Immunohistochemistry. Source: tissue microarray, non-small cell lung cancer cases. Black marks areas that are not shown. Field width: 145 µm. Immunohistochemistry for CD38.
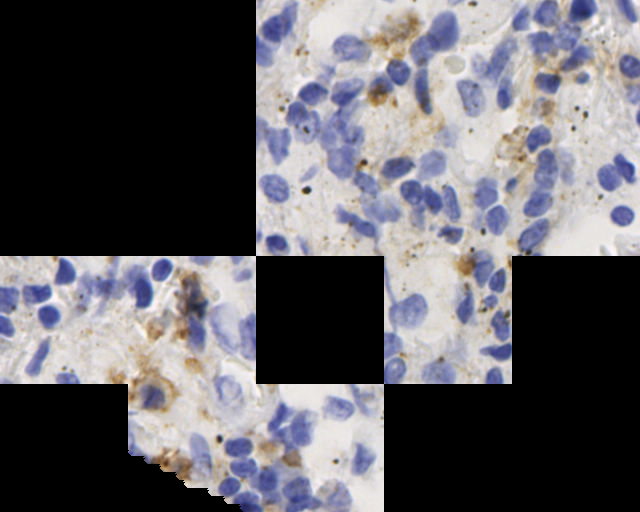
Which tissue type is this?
Alveolar tissue.